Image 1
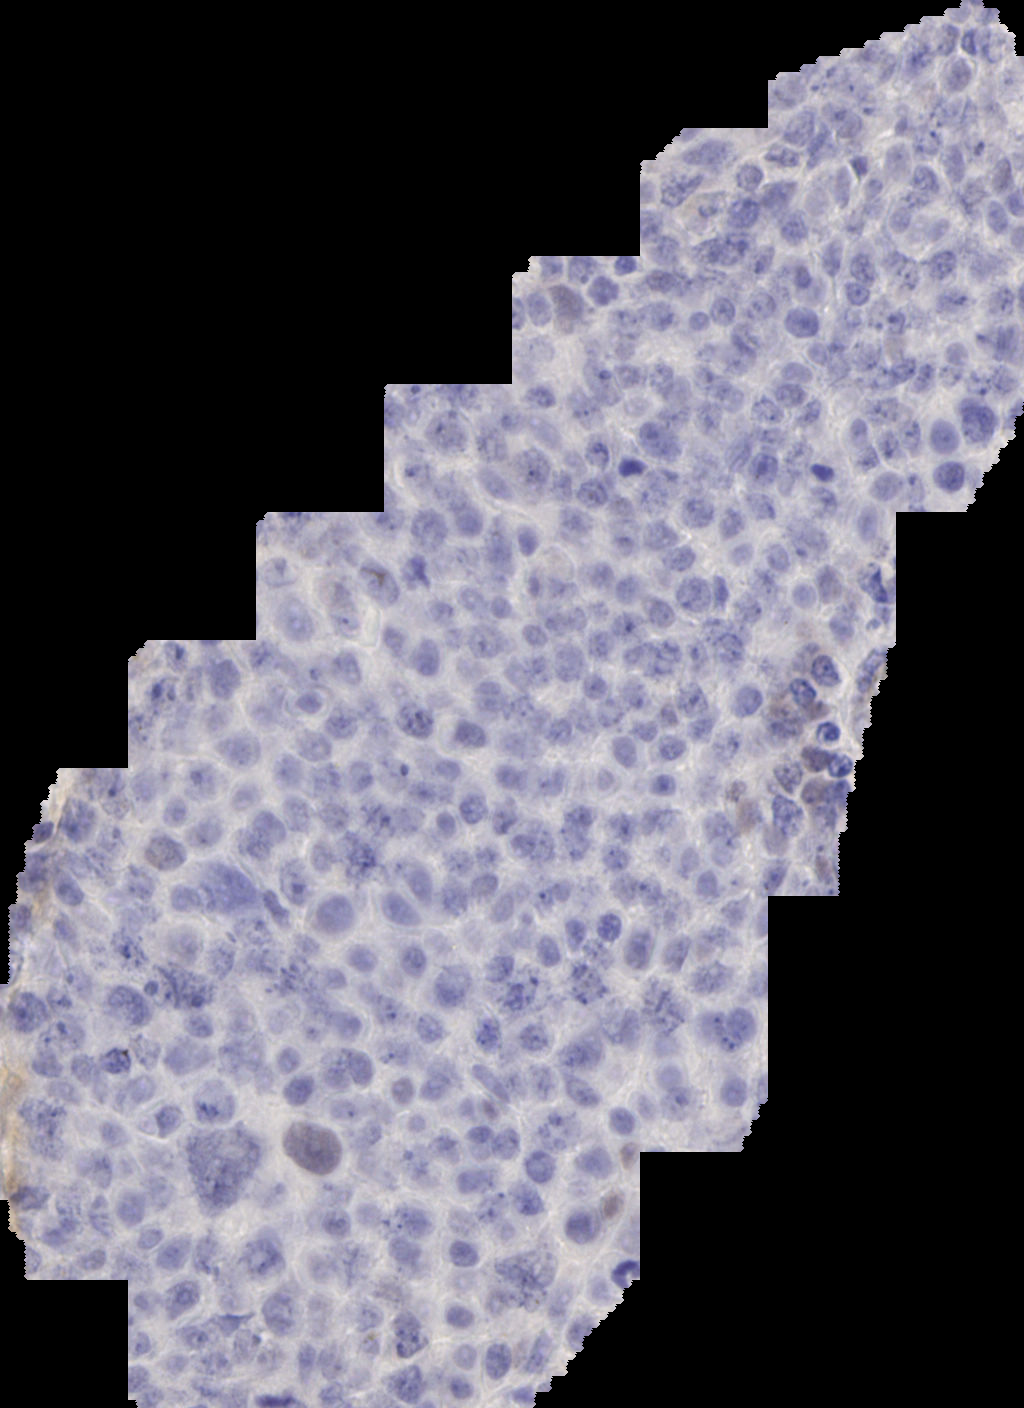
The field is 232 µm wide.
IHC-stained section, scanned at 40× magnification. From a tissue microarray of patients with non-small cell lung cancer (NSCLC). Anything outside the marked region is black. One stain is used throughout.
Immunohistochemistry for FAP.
The region was marked as tumor tissue.
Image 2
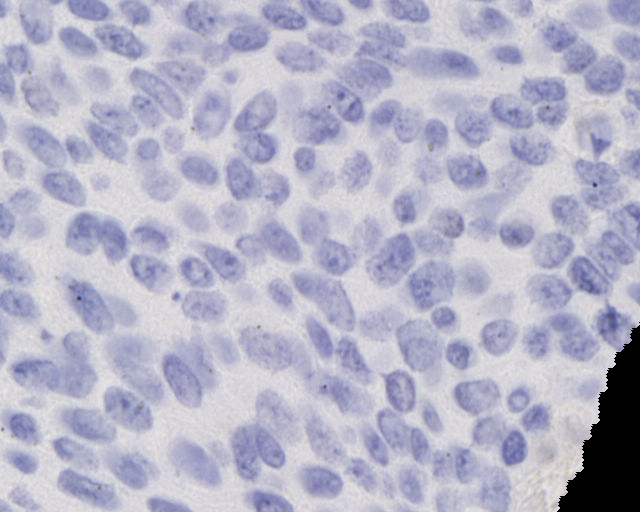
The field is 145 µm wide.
The field consists mainly of tumor tissue.
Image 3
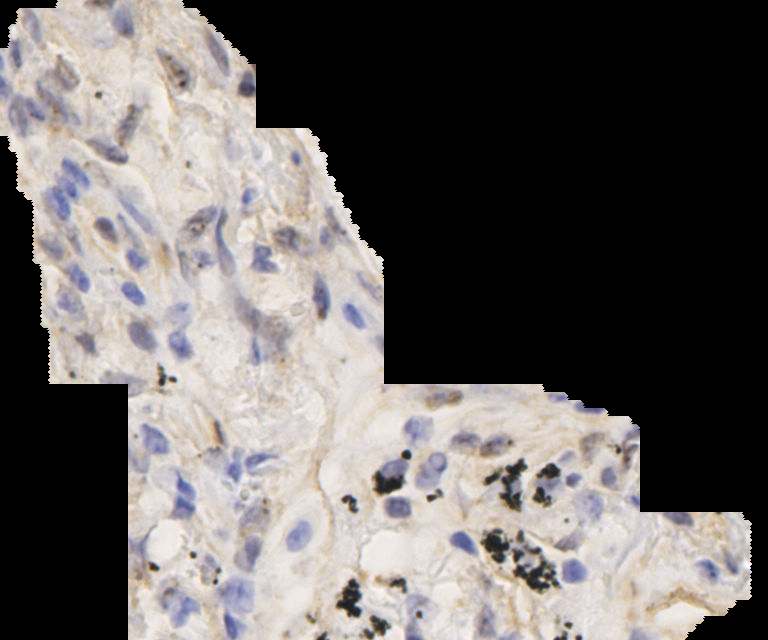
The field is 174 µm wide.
Predominantly stromal tissue.